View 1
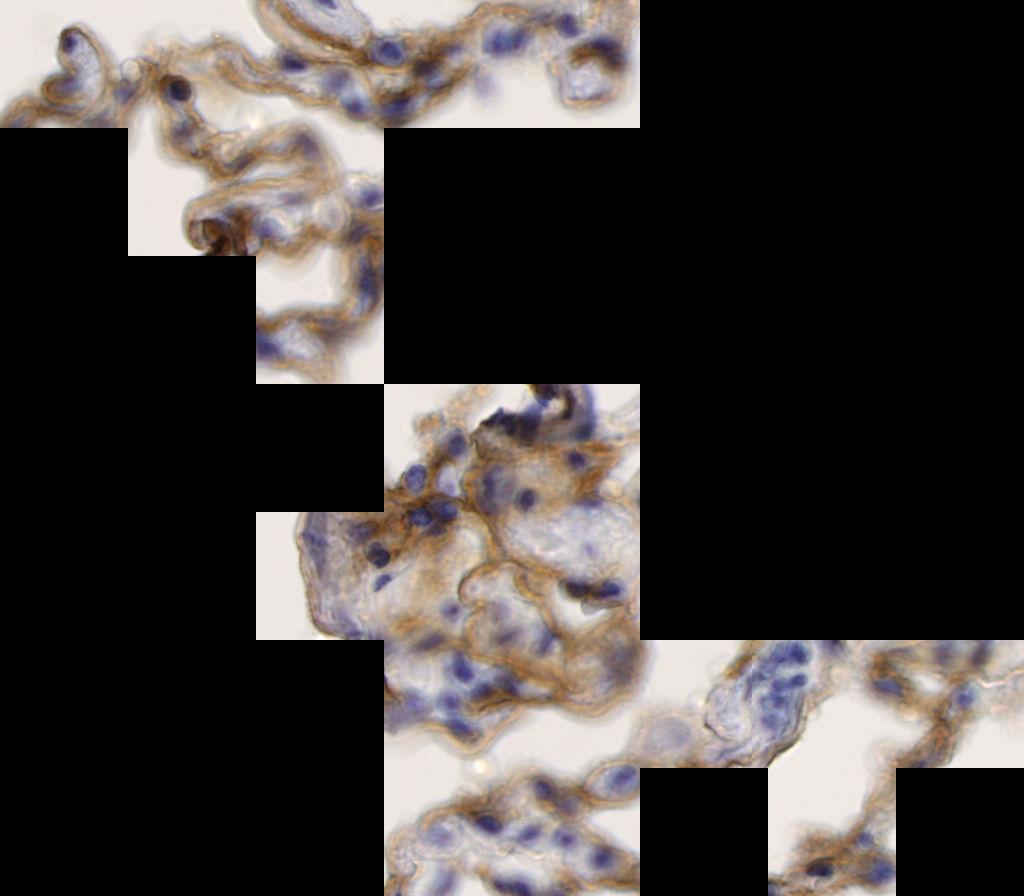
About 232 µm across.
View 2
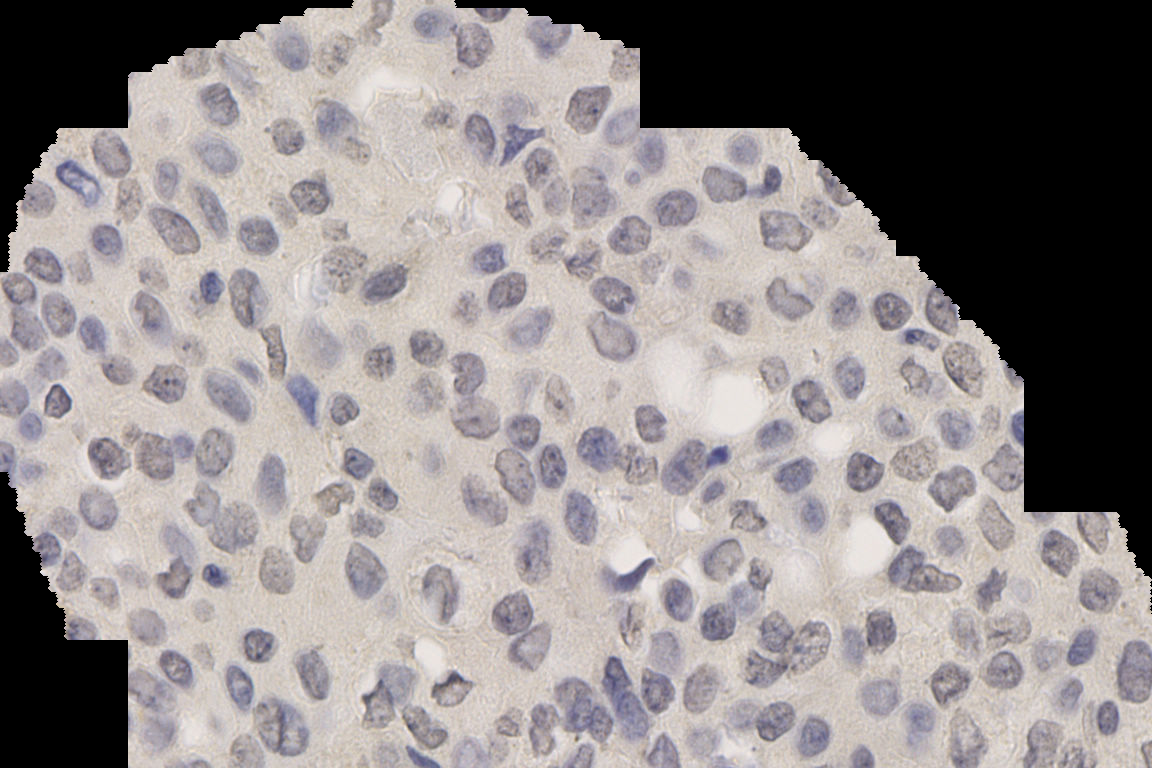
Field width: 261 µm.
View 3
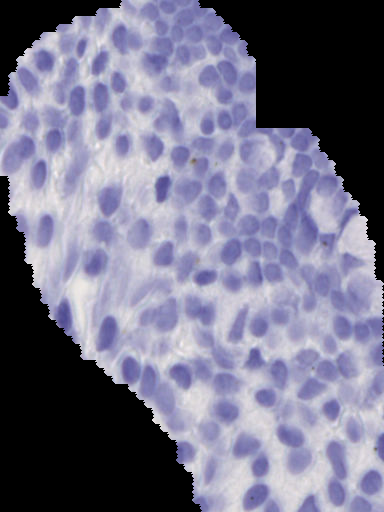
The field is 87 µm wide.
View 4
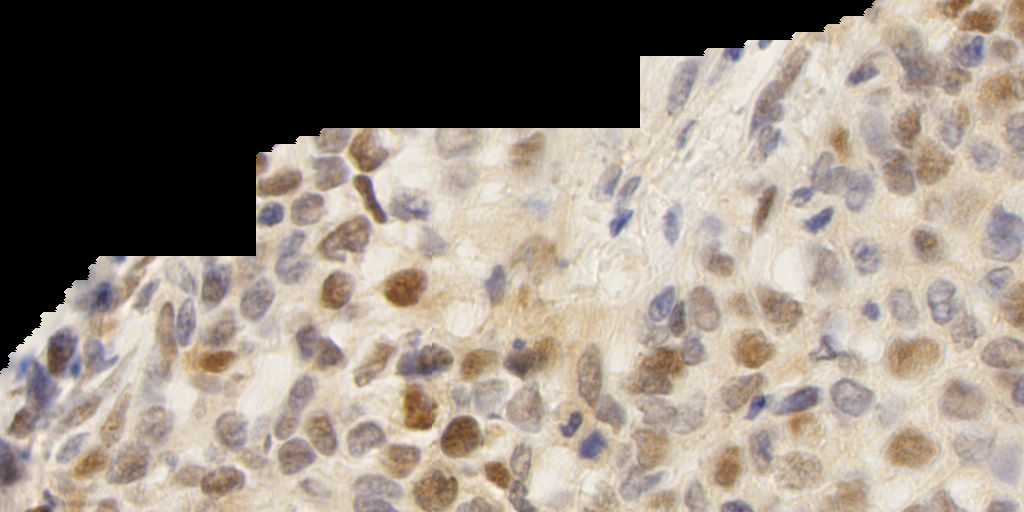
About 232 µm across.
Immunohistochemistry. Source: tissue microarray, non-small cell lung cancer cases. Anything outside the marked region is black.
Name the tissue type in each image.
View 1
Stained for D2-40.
Alveolar tissue.
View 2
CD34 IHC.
Tumor cells.
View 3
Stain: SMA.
Immune cells.
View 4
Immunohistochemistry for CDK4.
Tumor cells.